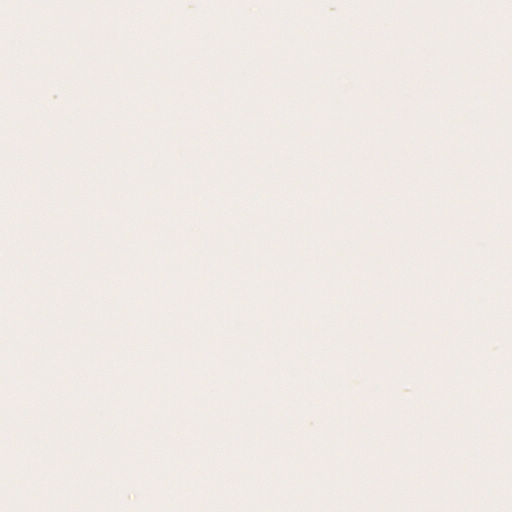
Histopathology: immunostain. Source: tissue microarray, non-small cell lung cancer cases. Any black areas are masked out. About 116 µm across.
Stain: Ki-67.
Tissue type: background.